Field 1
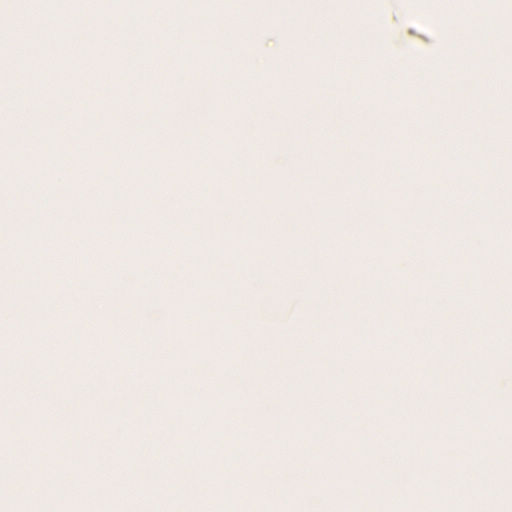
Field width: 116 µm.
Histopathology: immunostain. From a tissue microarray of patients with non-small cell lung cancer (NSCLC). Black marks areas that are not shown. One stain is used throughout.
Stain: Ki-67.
Background.
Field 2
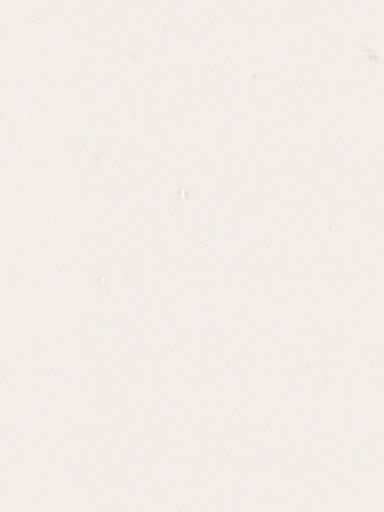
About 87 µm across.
Labeled "background".